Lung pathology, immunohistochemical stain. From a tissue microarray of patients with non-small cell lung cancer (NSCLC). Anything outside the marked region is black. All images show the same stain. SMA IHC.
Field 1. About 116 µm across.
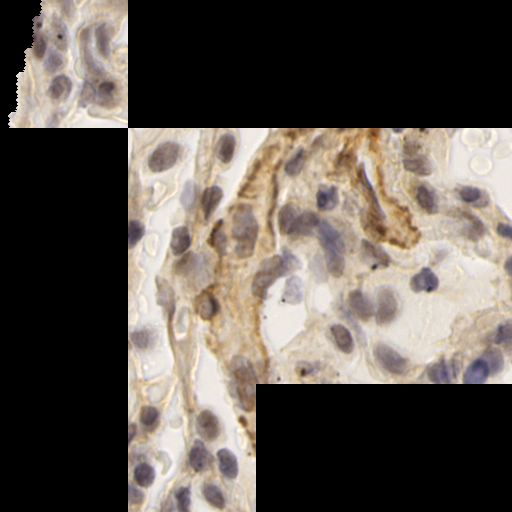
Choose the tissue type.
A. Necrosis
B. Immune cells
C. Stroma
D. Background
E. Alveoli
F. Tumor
E. Alveoli
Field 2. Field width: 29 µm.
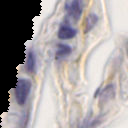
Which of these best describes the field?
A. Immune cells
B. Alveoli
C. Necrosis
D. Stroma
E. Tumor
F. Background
B. Alveoli